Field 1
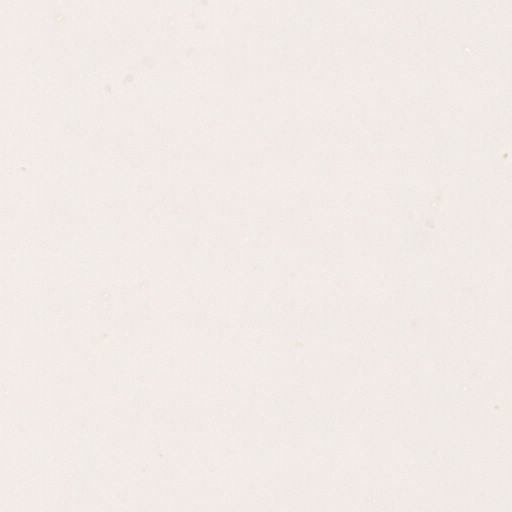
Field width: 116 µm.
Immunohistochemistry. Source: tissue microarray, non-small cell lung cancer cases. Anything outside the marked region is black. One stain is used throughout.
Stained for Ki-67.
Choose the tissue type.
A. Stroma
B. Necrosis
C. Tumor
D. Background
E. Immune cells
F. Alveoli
D. Background
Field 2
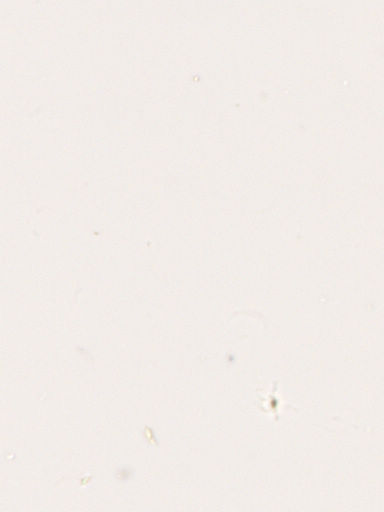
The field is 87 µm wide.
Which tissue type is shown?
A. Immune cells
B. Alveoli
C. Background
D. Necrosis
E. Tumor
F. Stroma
C. Background